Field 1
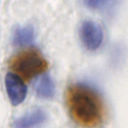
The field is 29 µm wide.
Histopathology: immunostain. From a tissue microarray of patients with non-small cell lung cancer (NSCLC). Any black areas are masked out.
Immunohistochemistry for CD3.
Alveoli.
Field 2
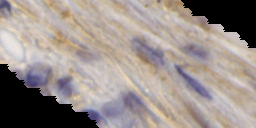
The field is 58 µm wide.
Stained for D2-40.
Stromal tissue.
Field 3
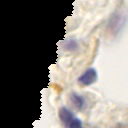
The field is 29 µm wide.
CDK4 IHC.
Predominantly alveoli.
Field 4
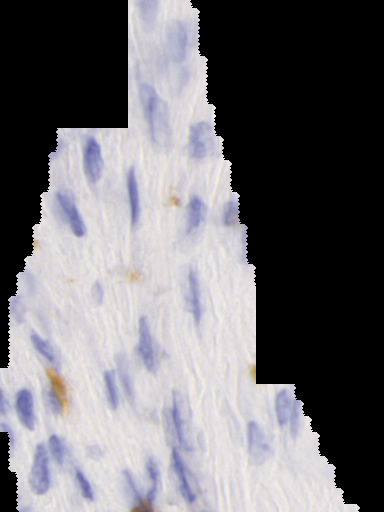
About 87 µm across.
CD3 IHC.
Stromal tissue.